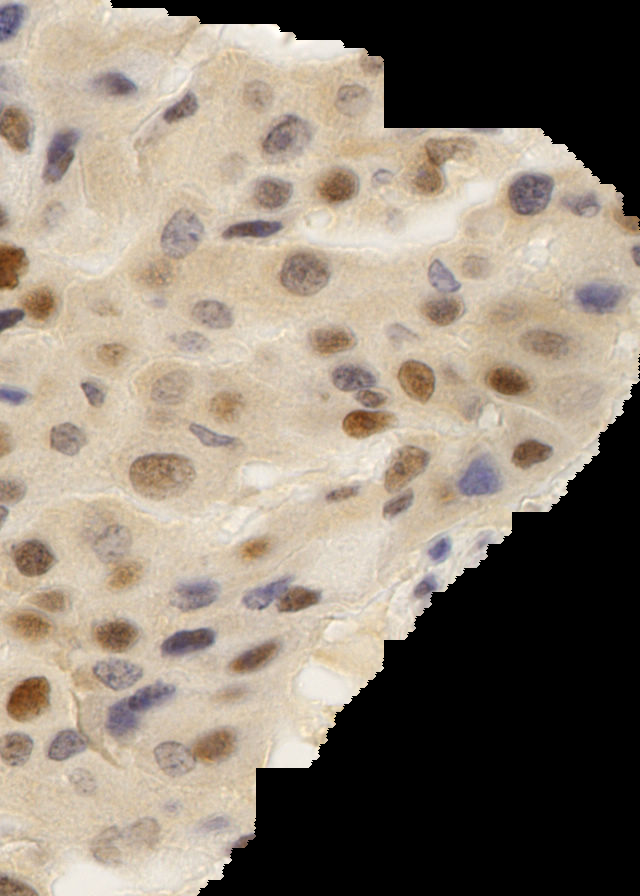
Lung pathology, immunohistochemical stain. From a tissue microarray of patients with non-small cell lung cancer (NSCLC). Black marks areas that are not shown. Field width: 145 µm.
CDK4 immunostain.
{"tissue": "tumor"}